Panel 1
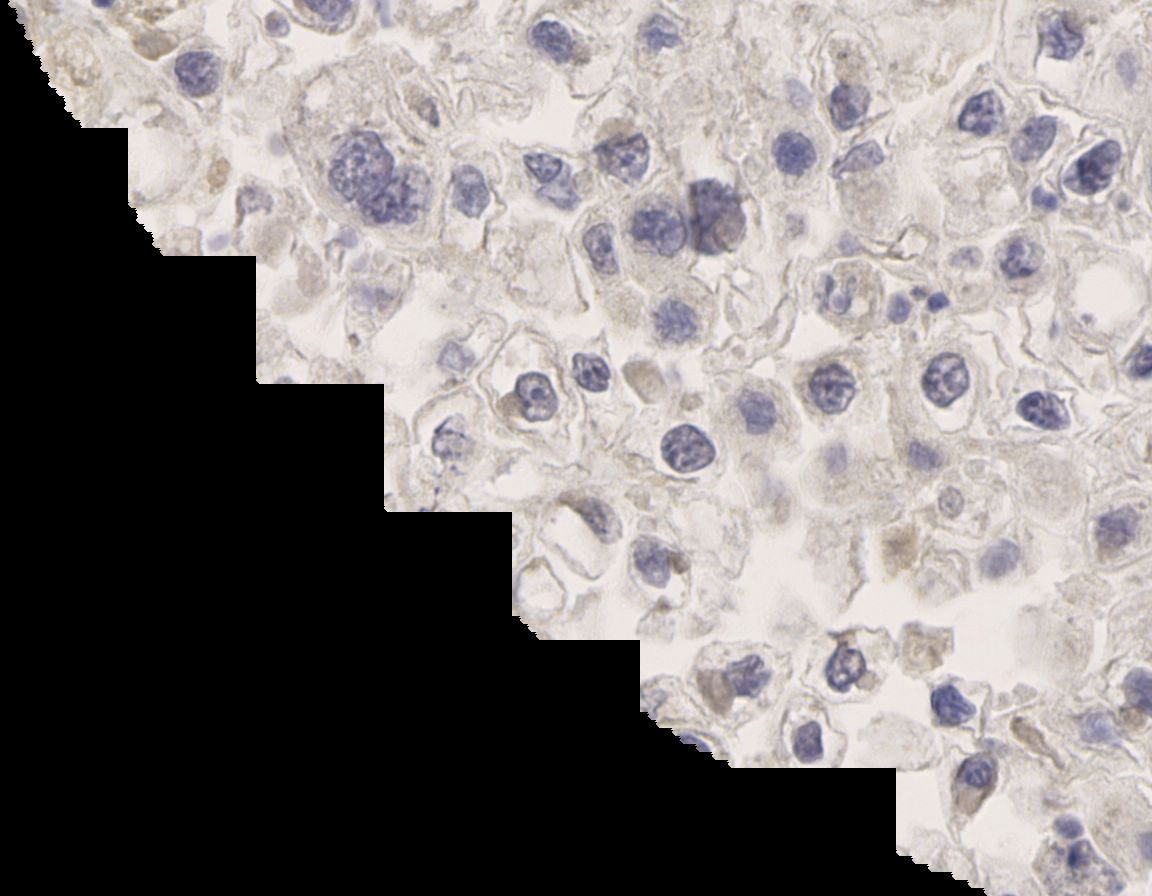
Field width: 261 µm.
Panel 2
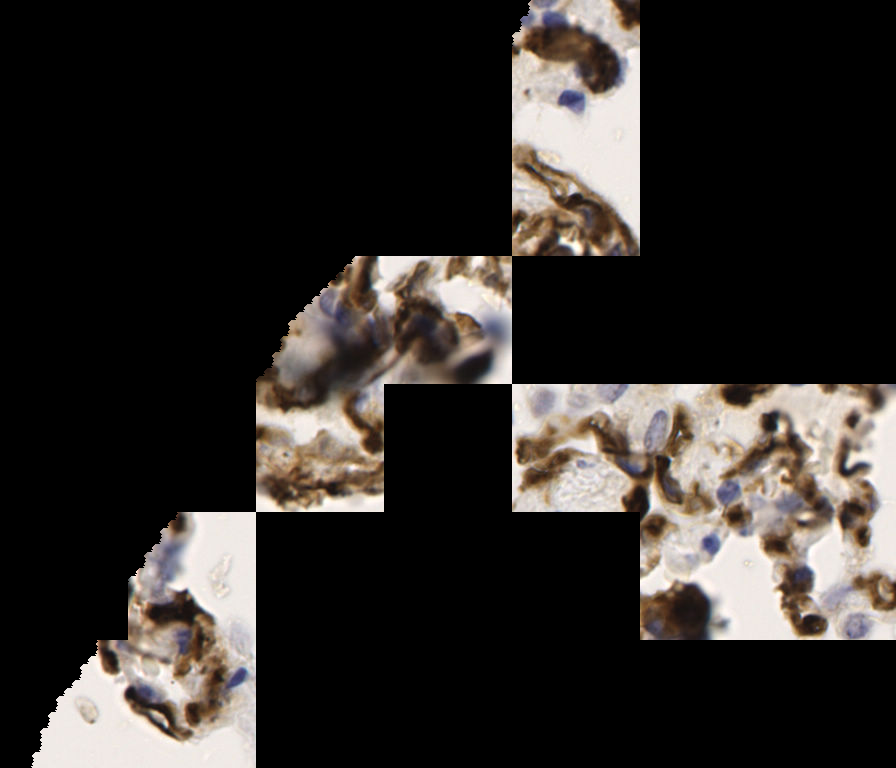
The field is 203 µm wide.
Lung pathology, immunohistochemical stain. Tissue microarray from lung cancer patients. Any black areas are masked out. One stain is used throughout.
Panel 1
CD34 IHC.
The region was marked as tumor cells.
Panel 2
This field shows alveoli.